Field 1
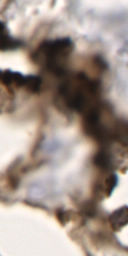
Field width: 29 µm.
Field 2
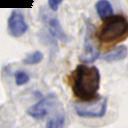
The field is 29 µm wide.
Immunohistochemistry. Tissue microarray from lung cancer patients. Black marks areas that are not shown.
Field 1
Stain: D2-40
Tissue: alveoli
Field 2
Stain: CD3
Tissue: alveoli